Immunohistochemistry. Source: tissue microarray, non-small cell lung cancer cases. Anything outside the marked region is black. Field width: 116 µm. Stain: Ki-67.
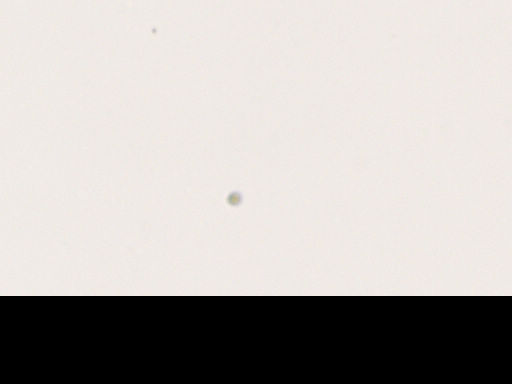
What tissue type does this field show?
Background.